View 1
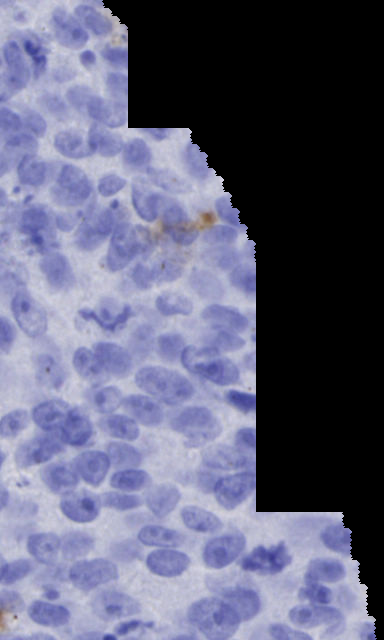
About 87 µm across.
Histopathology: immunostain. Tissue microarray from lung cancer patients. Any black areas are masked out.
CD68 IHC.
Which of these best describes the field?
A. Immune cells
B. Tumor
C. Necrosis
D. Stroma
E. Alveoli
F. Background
B. Tumor
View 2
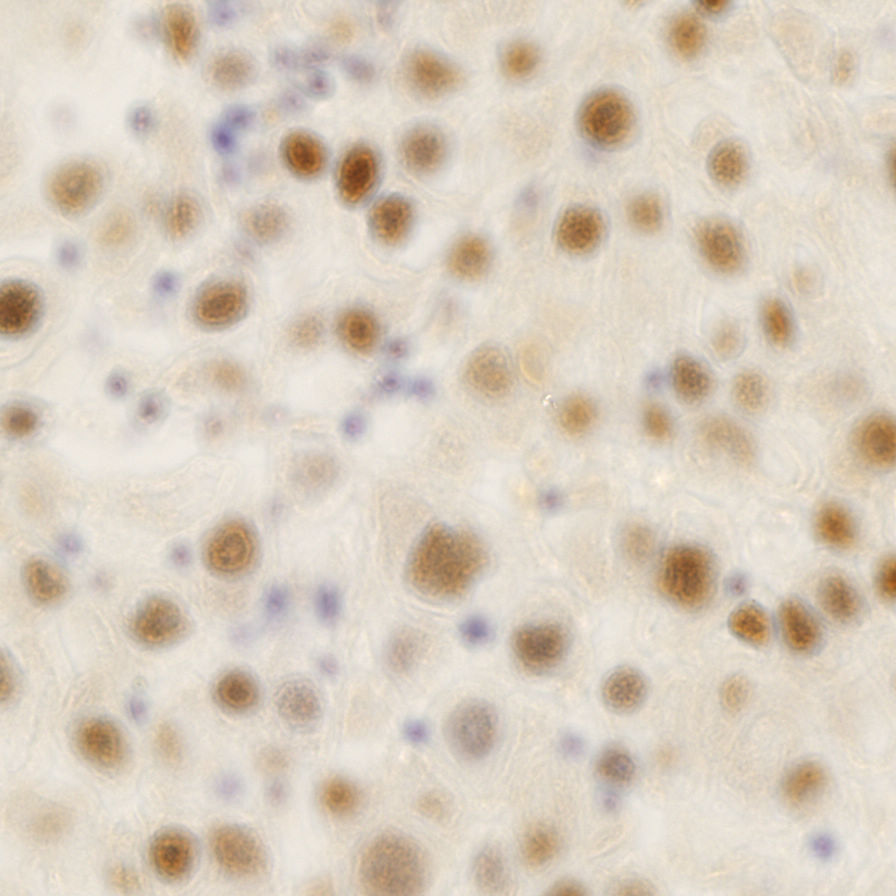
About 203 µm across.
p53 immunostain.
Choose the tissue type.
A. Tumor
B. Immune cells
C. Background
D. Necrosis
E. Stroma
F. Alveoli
A. Tumor